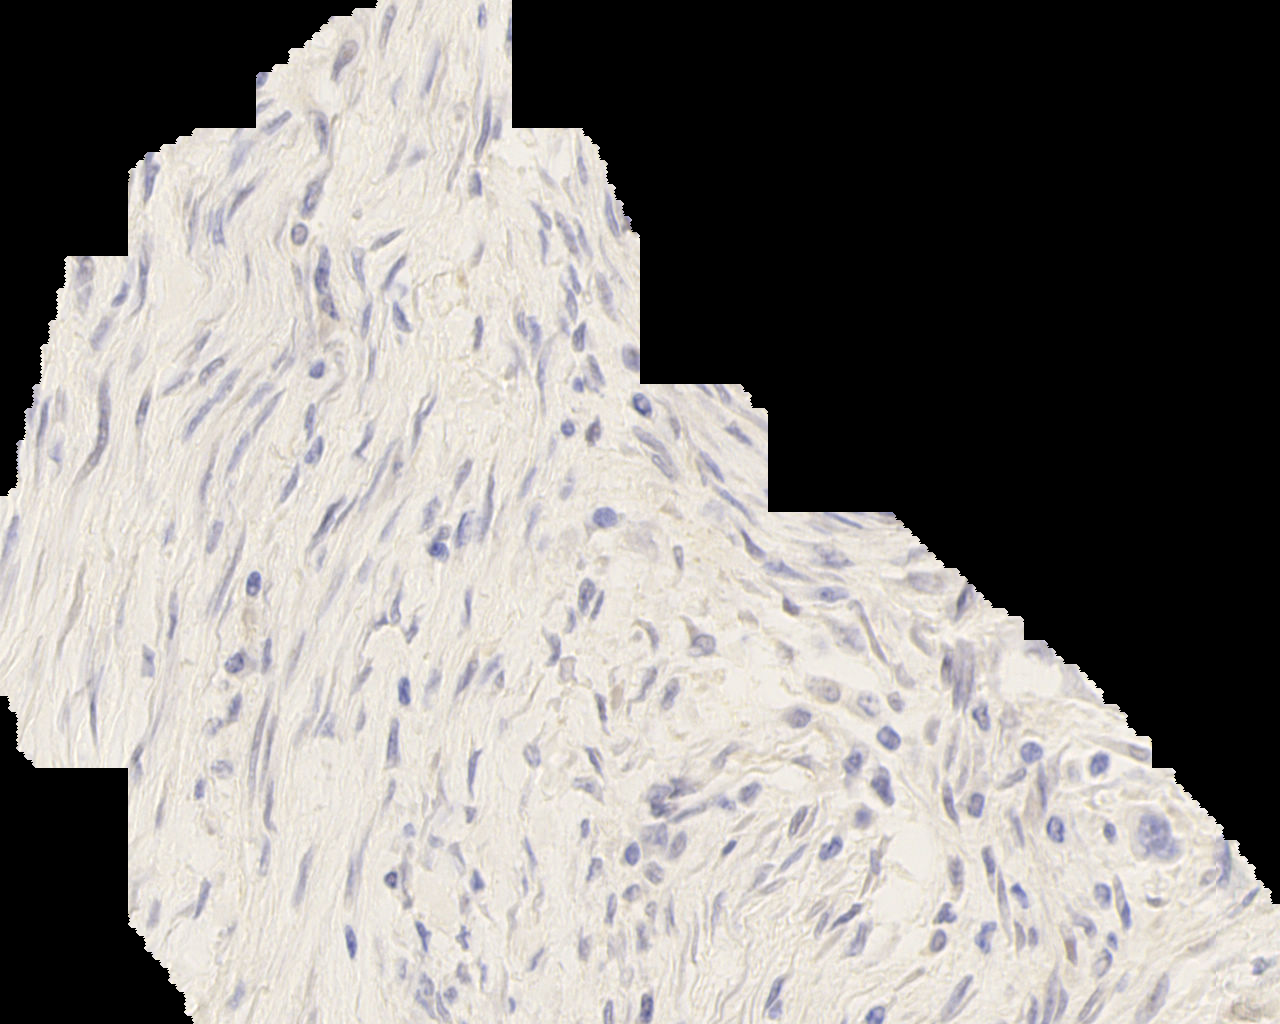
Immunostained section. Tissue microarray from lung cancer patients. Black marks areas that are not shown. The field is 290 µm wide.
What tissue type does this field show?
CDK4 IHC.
Stroma.